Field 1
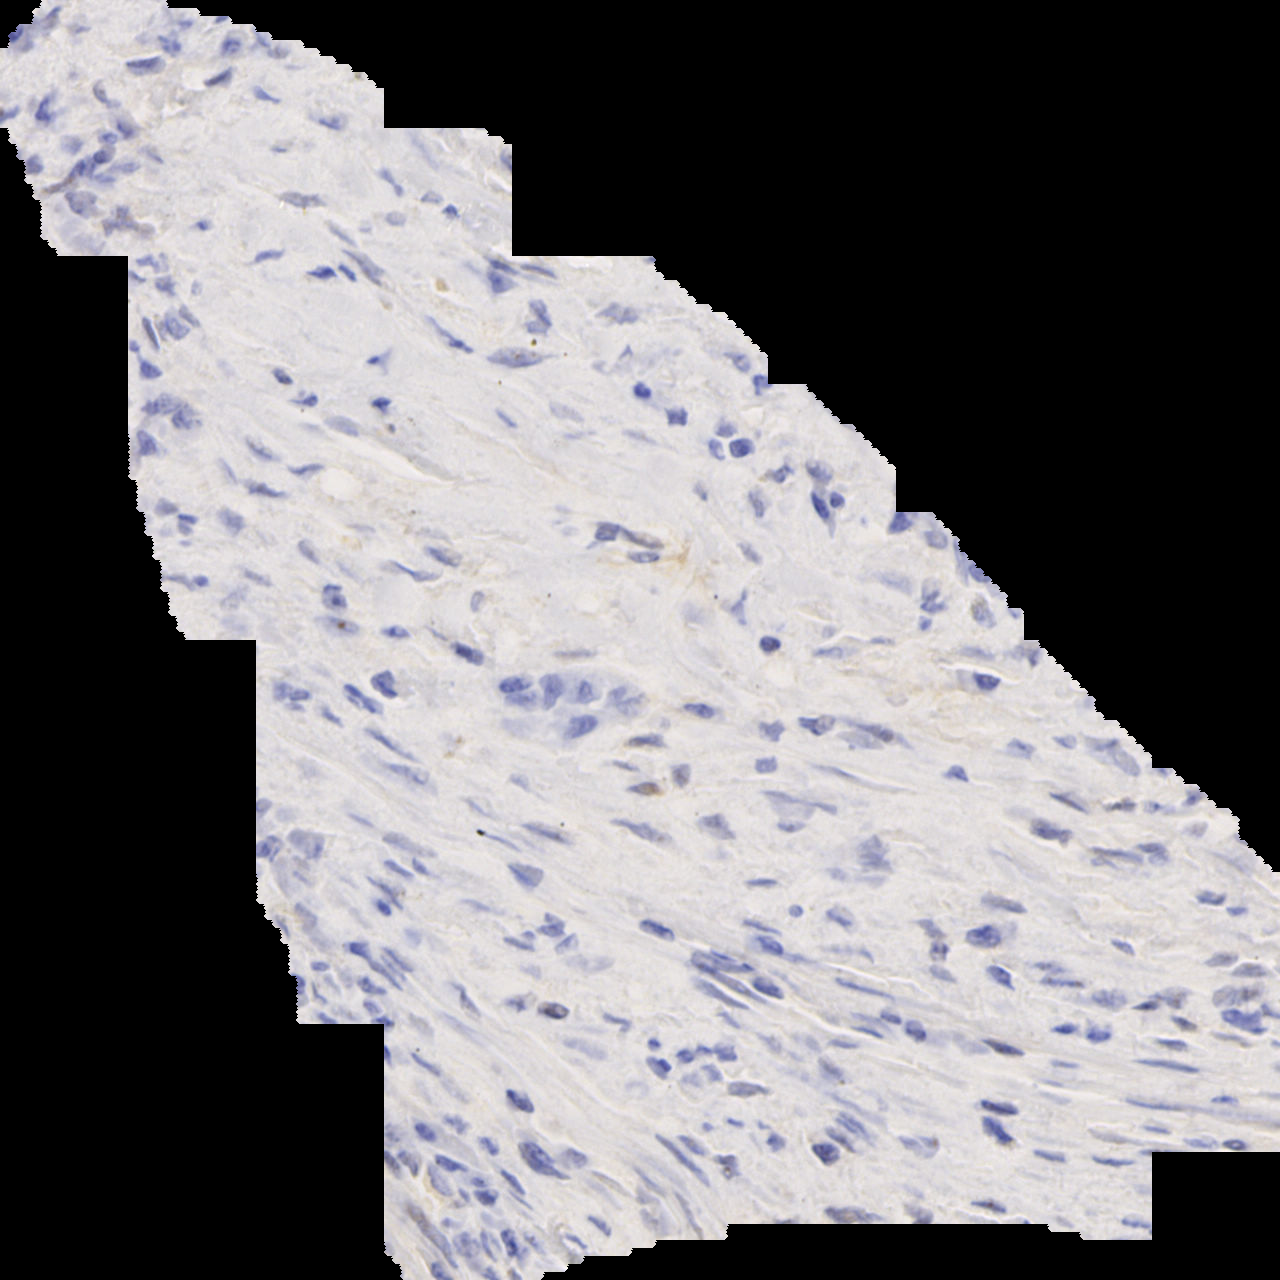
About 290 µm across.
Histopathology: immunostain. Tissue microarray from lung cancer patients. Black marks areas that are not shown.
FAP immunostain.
The region was marked as stromal tissue.
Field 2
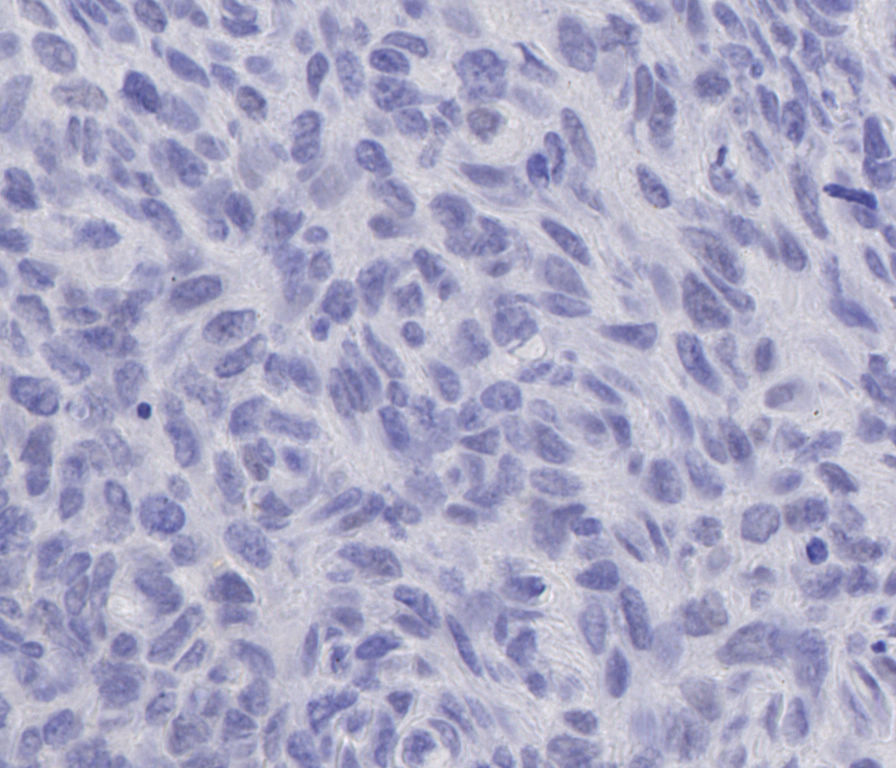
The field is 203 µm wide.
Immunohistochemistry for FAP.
This field shows tumor cells.
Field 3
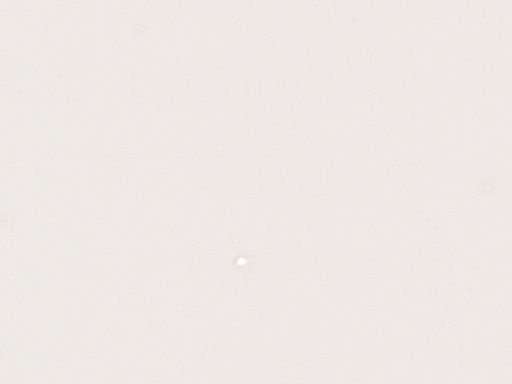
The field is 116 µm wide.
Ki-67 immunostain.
Labeled "background".